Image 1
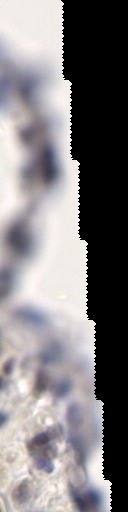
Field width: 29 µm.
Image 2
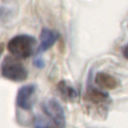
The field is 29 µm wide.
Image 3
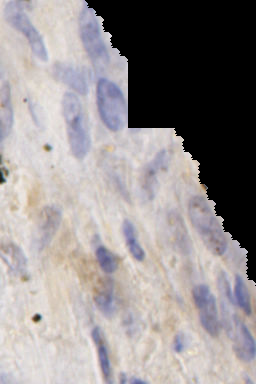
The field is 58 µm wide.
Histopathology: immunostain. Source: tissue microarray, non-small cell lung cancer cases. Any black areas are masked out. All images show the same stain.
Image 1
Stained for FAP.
The field consists mainly of alveolar tissue.
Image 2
Tissue type: alveolar tissue.
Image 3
The region was marked as stromal tissue.